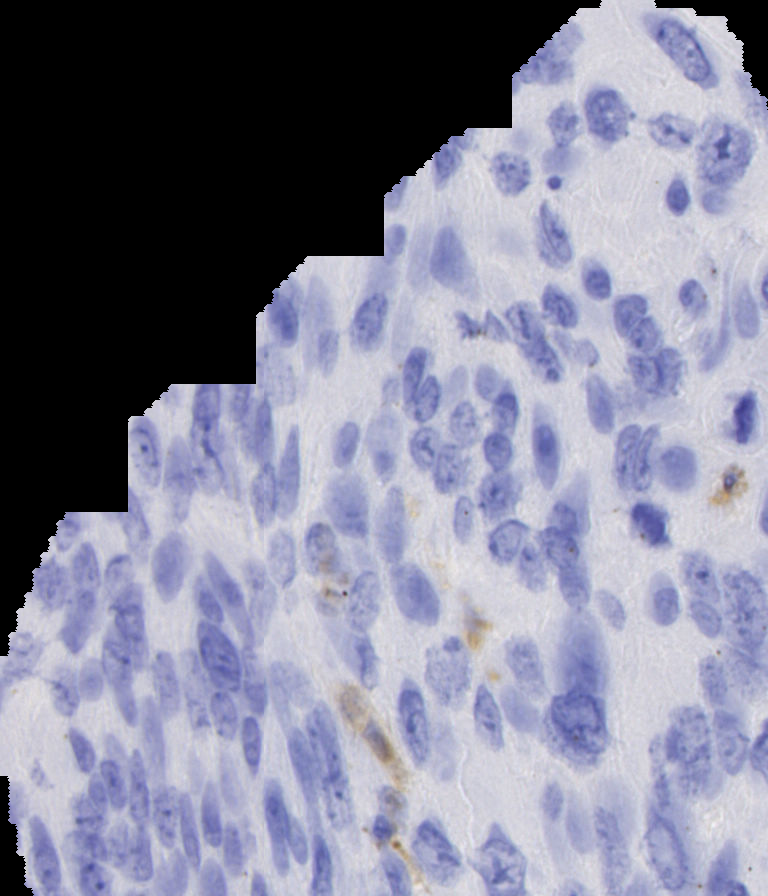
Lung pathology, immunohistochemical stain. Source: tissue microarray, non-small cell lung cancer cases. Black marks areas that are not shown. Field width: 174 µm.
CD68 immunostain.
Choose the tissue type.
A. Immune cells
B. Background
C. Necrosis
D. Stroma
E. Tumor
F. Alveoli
E. Tumor